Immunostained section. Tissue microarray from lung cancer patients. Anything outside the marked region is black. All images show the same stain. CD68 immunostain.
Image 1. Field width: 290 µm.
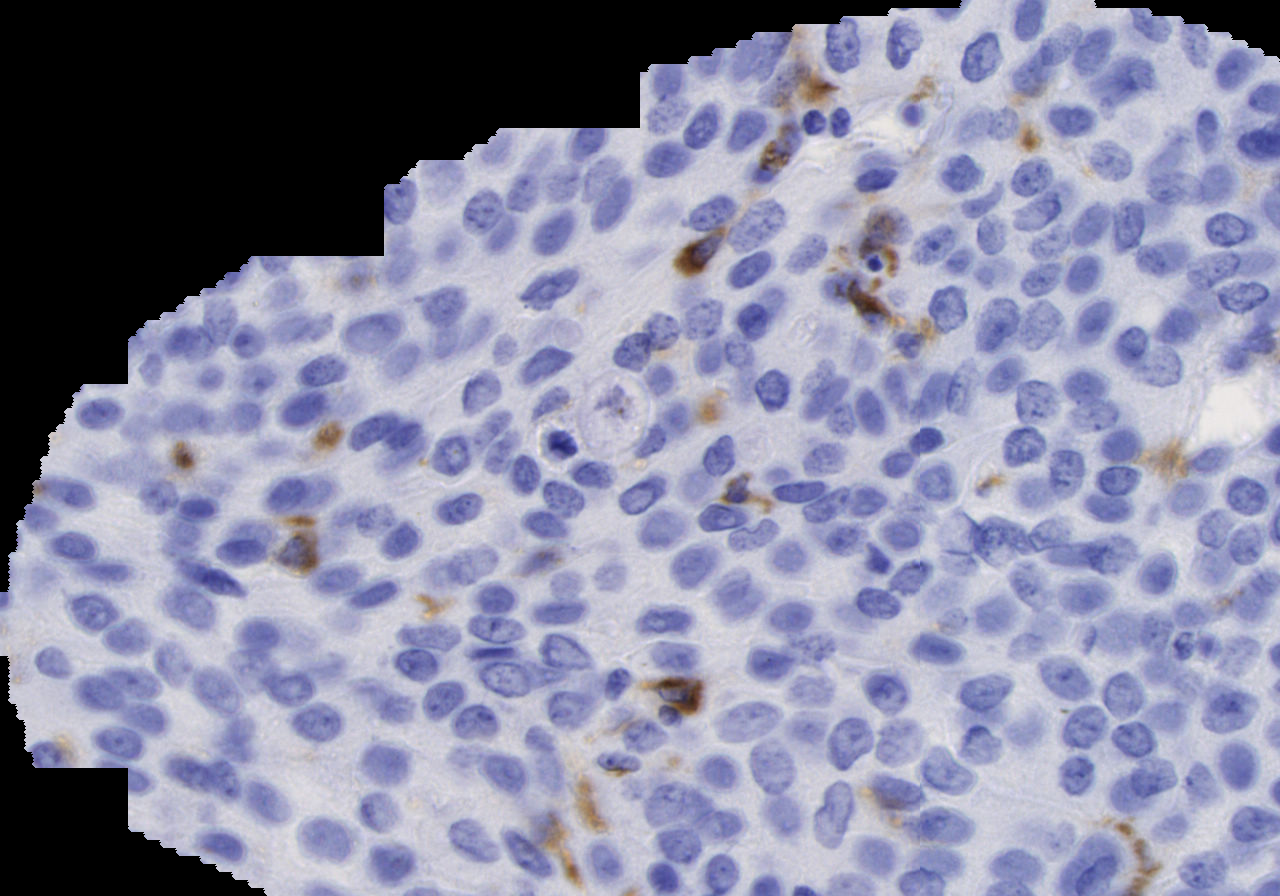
The field consists mainly of tumor tissue.
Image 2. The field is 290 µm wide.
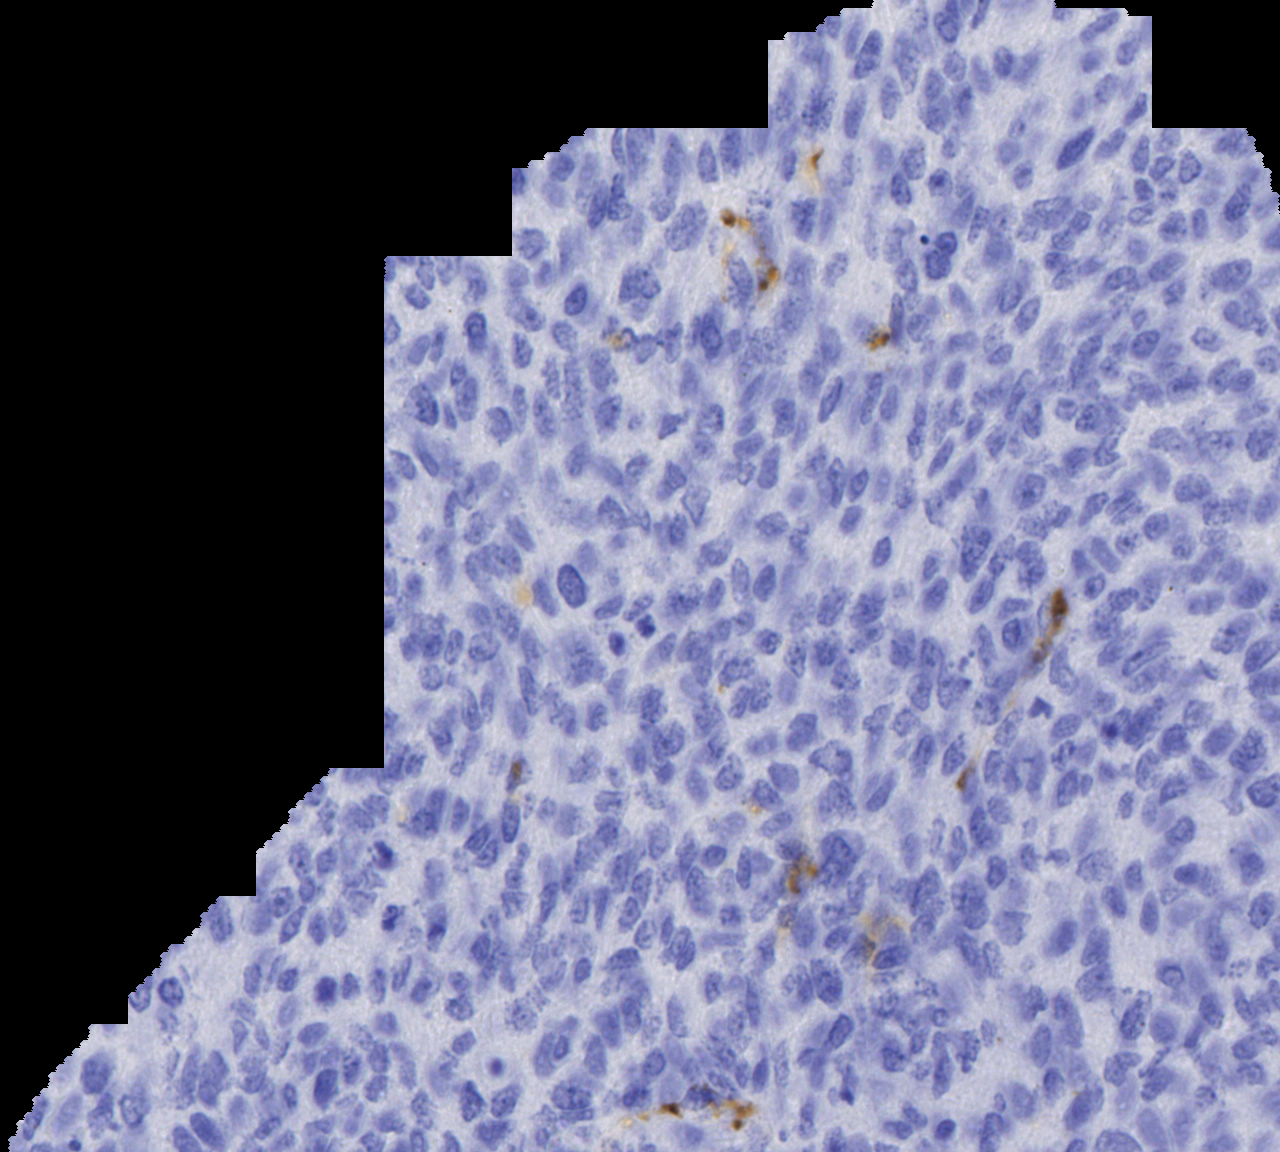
The region was marked as tumor tissue.